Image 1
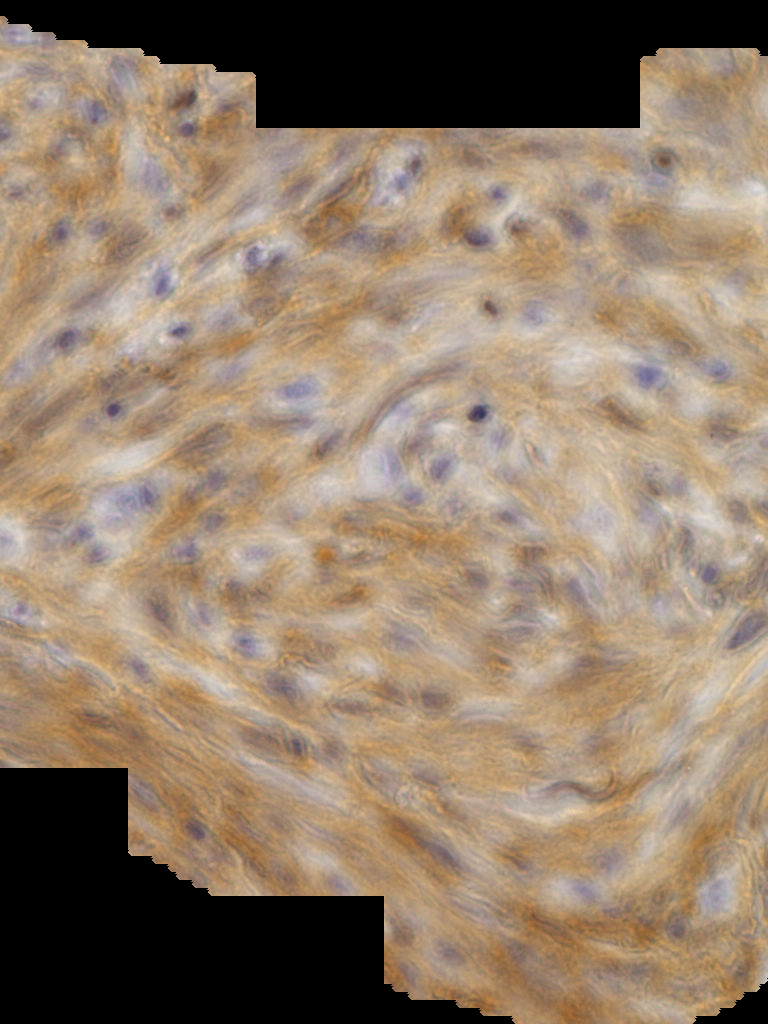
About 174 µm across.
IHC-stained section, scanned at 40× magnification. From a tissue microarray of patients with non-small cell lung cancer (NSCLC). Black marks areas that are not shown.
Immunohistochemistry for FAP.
Stromal tissue.
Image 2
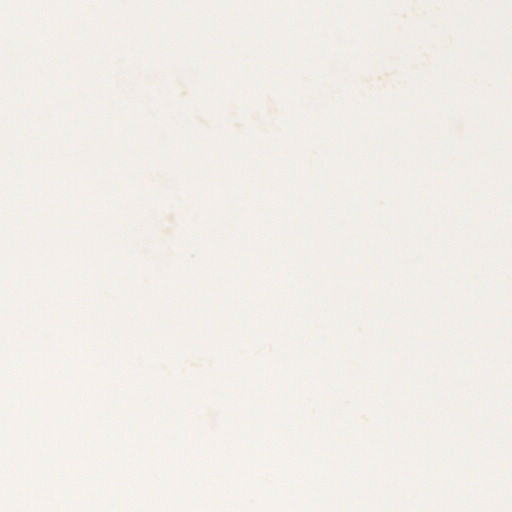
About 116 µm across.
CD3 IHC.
Labeled "background".
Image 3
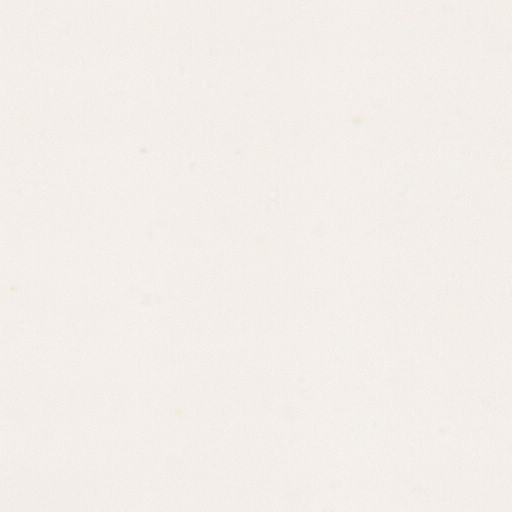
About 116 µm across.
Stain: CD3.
Background.
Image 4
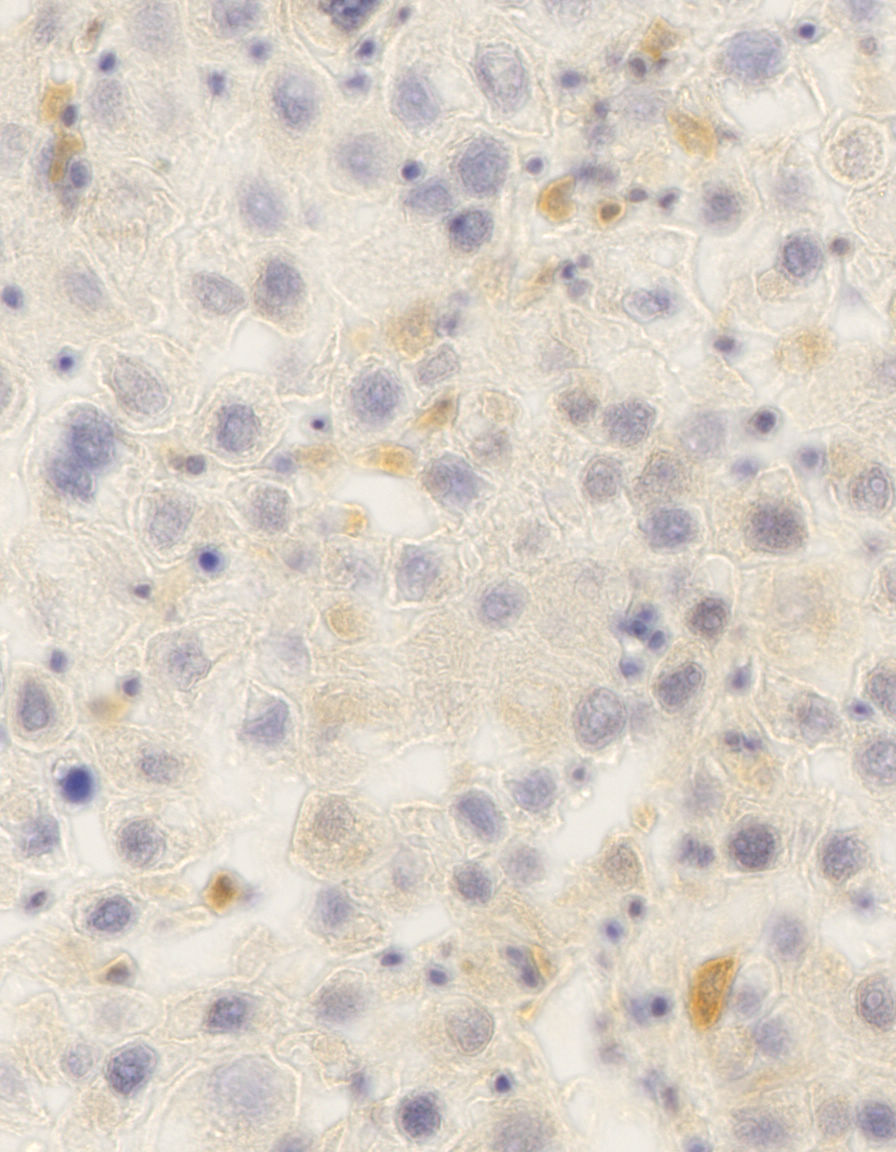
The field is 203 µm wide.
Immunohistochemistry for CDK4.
This field shows tumor cells.